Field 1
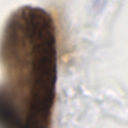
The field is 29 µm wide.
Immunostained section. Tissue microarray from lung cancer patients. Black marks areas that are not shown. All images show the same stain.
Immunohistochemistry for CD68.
The region was marked as alveoli.
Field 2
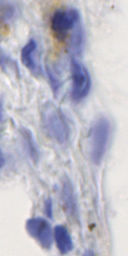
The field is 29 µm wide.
Tissue type: alveoli.
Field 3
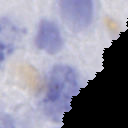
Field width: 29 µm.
This field shows tumor.